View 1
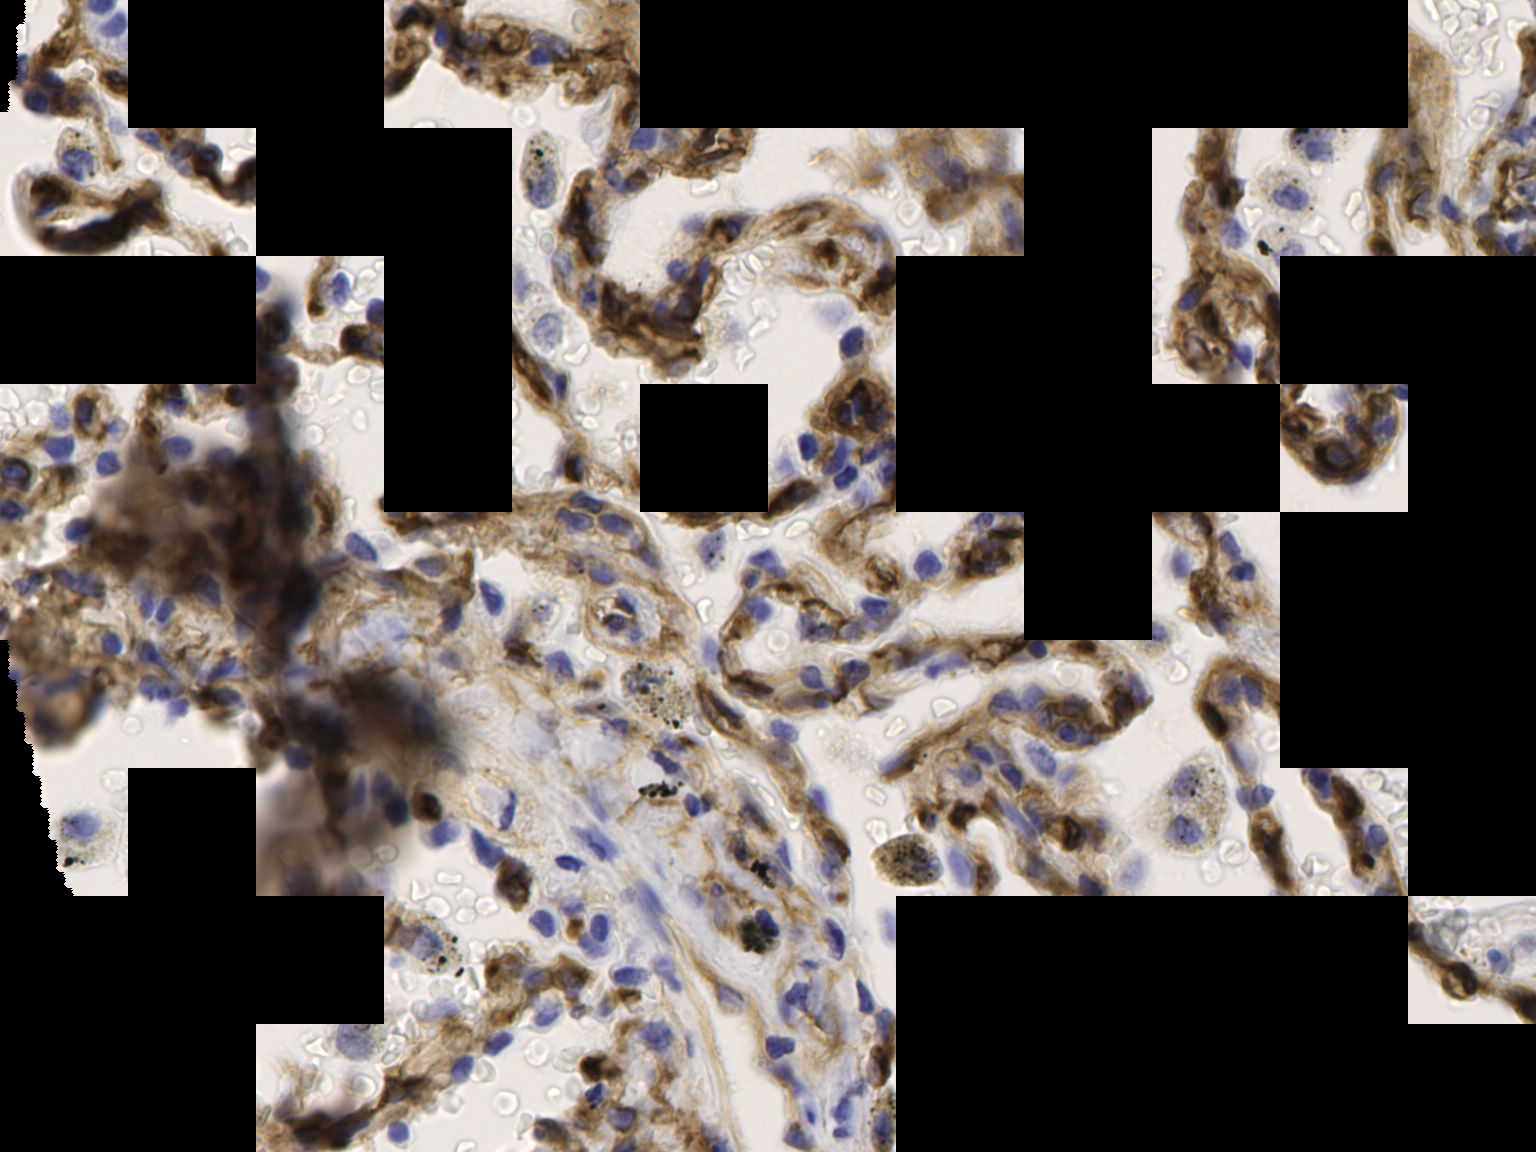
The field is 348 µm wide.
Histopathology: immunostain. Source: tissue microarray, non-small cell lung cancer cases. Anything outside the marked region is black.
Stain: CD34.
Tissue type: alveolar tissue.
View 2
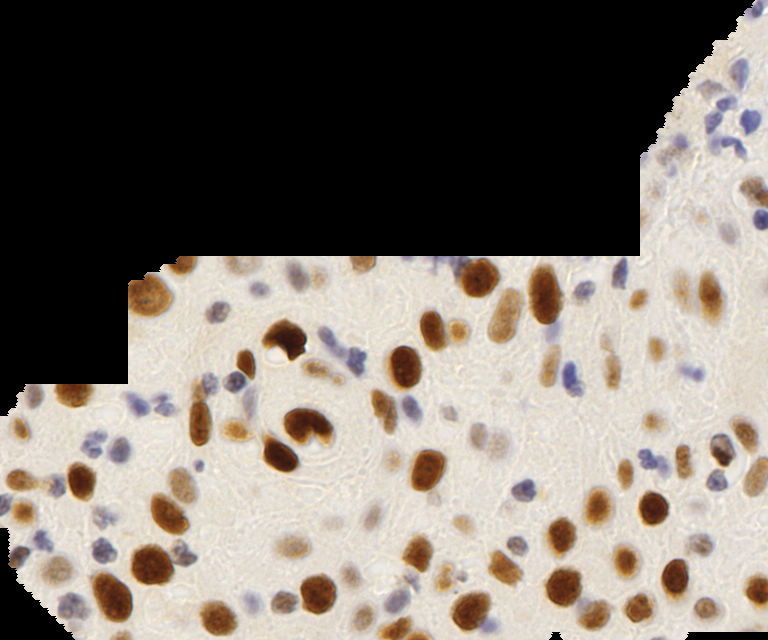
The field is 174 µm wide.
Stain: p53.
The field consists mainly of tumor cells.
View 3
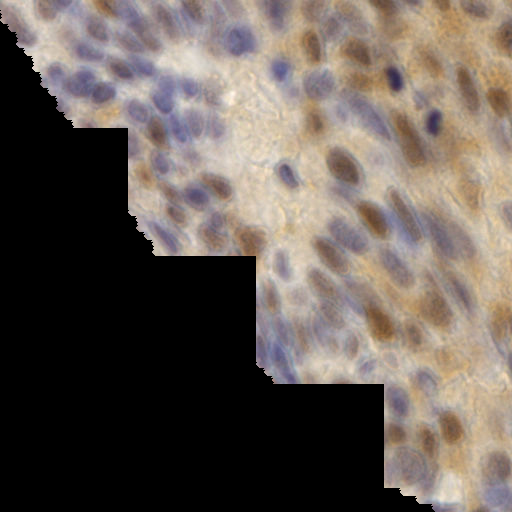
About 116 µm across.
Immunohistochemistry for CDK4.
The field consists mainly of tumor cells.